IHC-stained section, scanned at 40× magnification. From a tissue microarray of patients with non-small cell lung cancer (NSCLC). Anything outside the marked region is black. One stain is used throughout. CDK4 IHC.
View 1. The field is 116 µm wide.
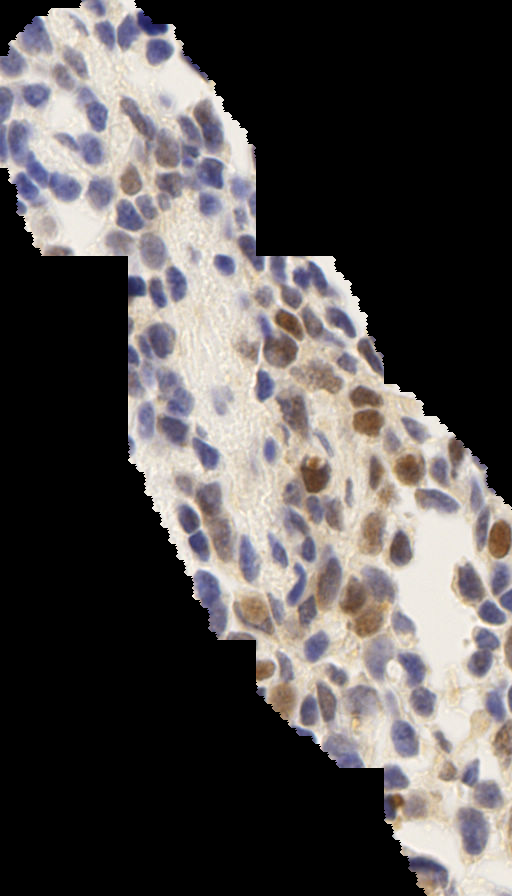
Predominantly tumor tissue.
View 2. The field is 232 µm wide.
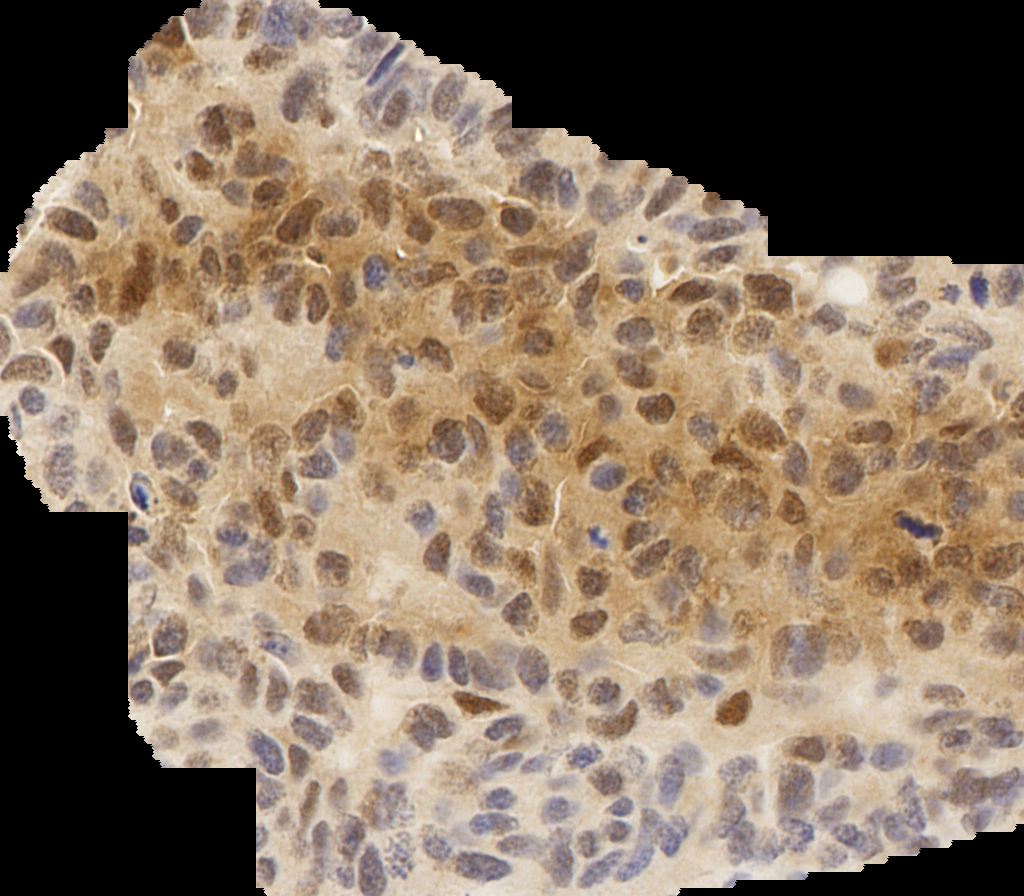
Tissue type: tumor tissue.
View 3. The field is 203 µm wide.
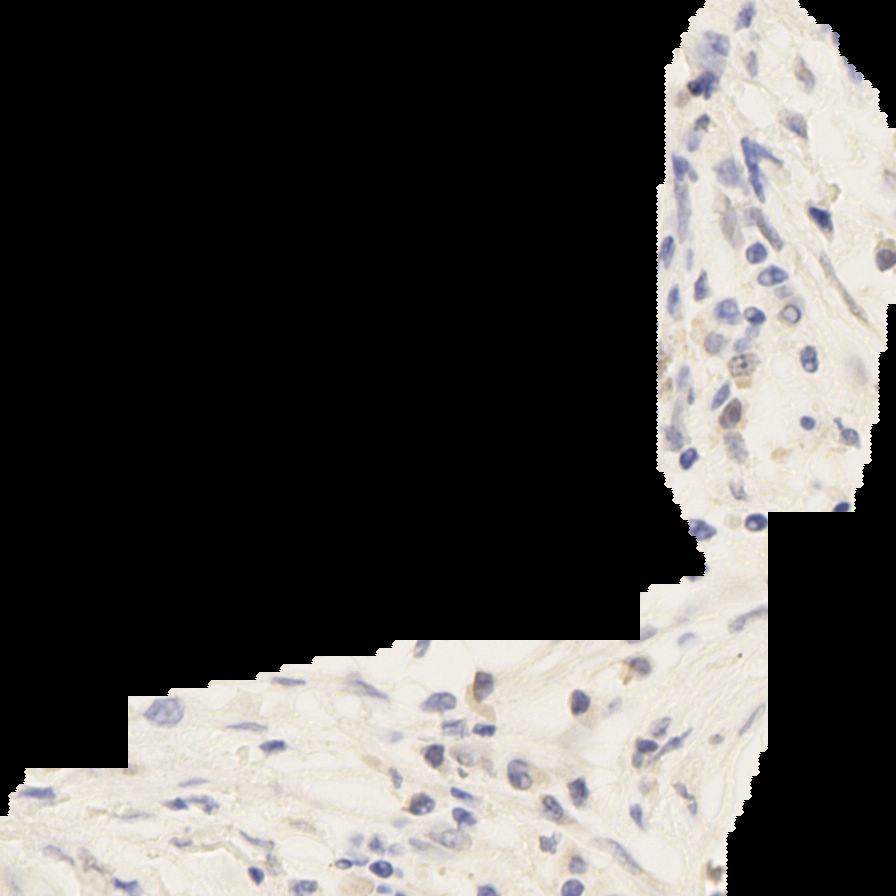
This field shows stroma.
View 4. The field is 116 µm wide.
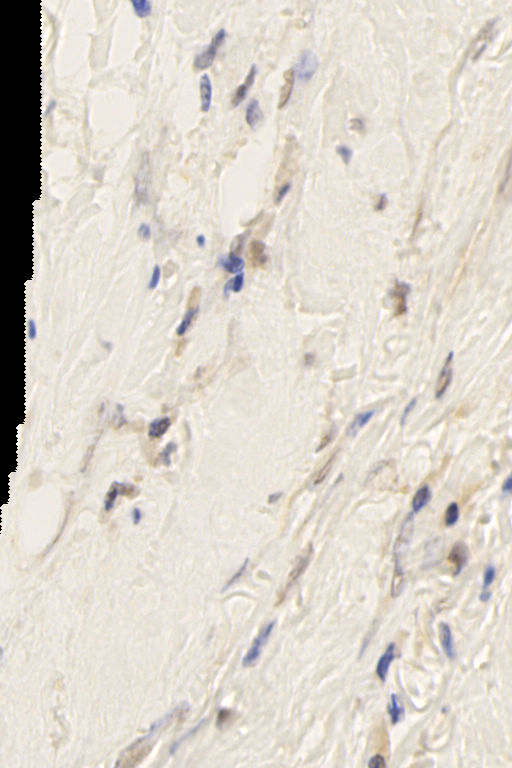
Tissue type: stroma.